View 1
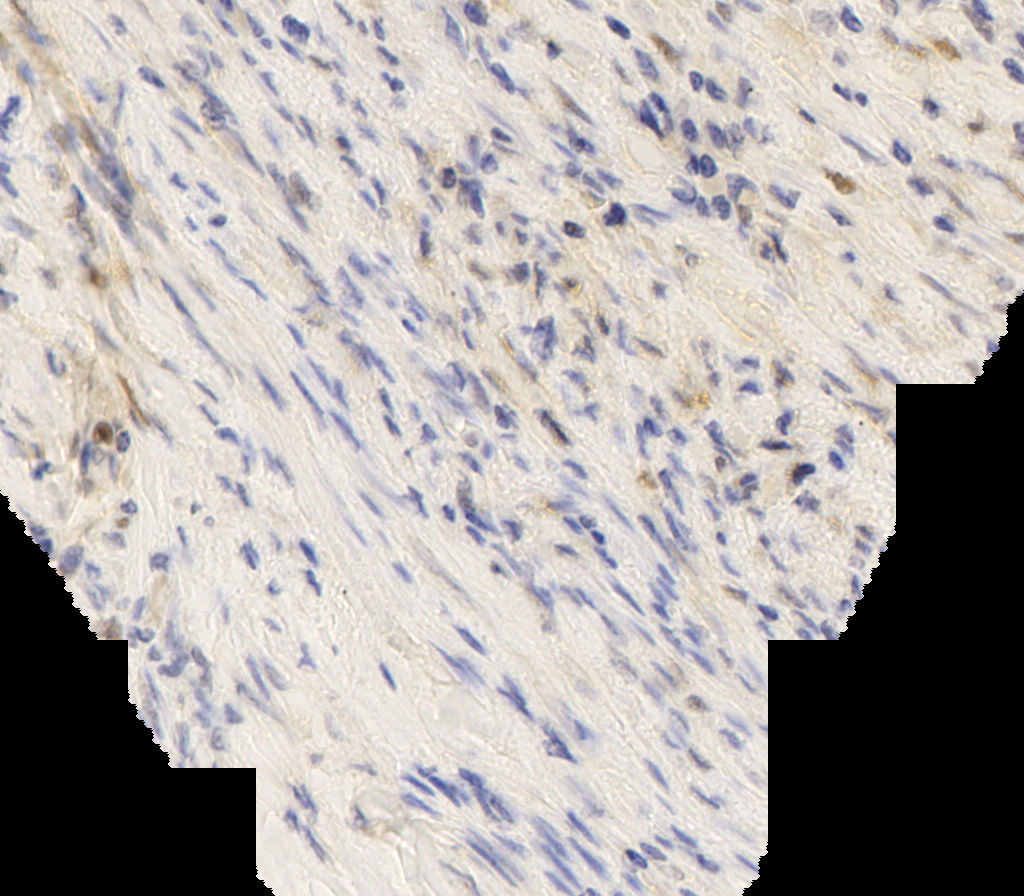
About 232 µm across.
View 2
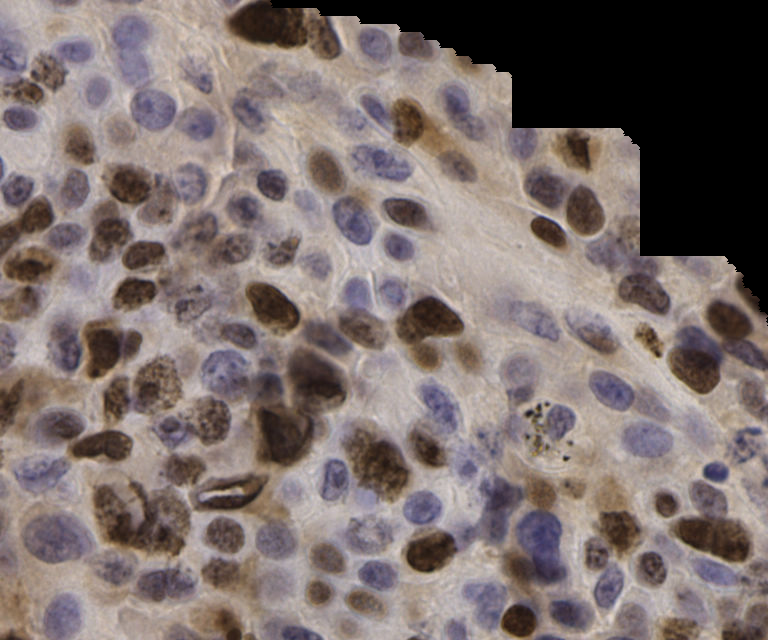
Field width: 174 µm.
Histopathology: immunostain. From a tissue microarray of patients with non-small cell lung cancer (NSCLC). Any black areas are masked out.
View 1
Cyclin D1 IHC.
Predominantly stroma.
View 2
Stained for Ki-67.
The region was marked as tumor cells.